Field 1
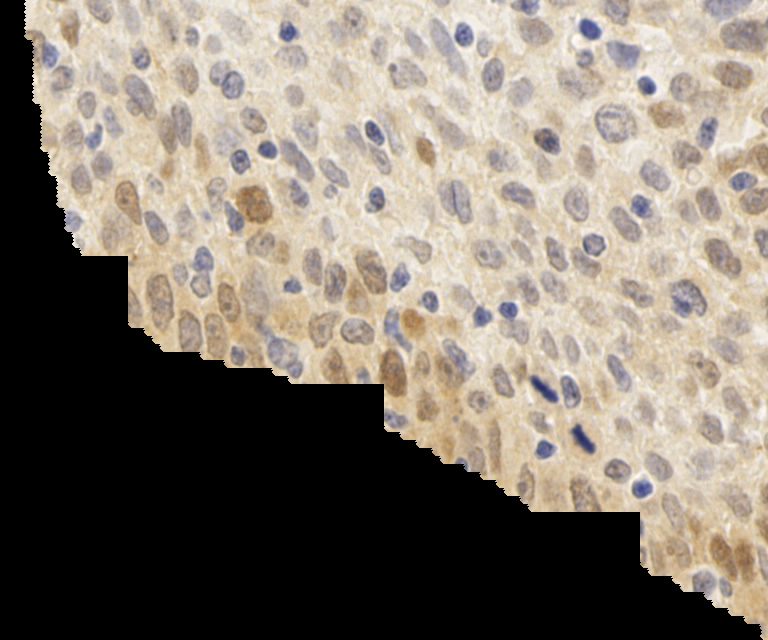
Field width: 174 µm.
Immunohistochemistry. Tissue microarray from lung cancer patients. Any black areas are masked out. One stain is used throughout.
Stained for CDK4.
Predominantly tumor tissue.
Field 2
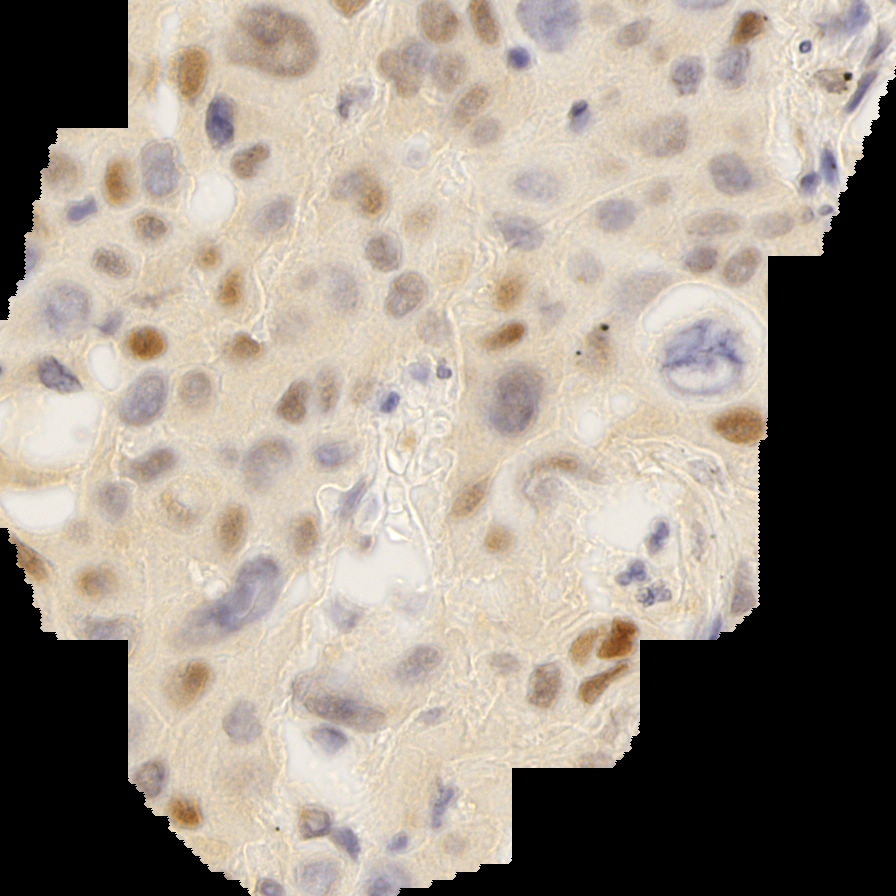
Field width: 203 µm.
Predominantly tumor tissue.
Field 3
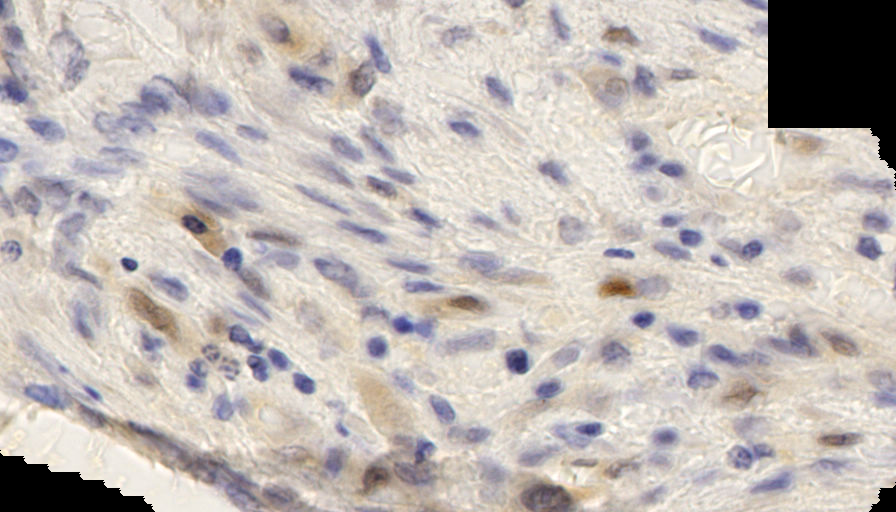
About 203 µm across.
This field shows stromal tissue.